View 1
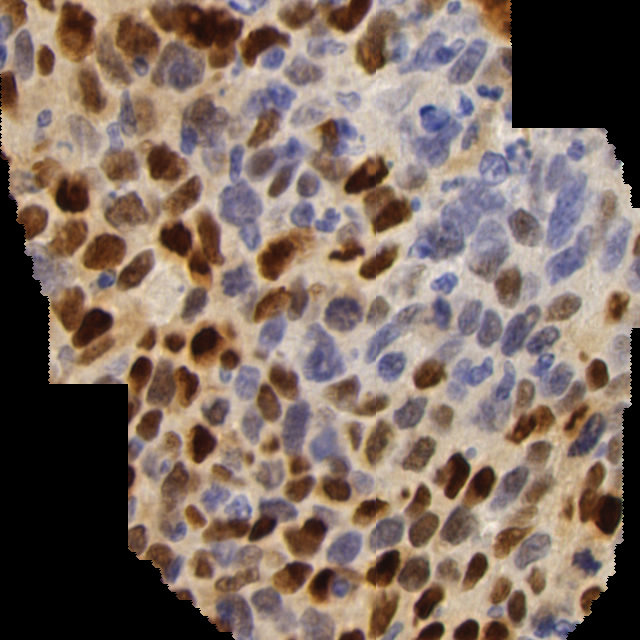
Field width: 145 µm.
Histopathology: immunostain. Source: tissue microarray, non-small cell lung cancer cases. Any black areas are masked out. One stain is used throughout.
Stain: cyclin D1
Tissue: tumor
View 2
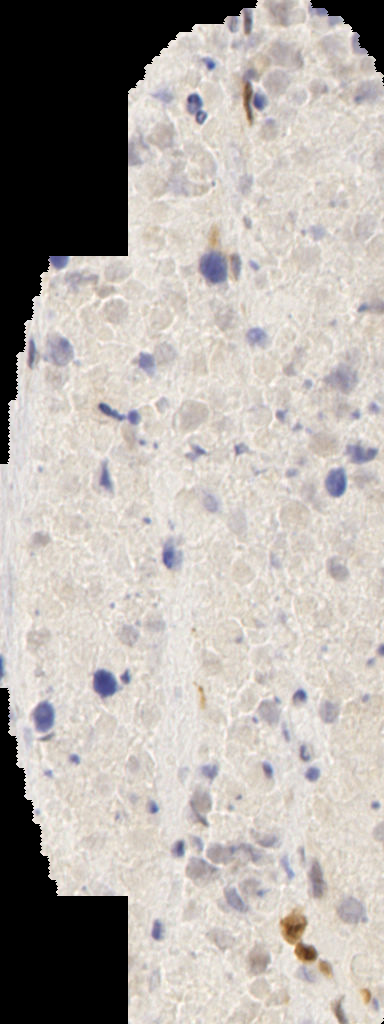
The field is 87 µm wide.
Tissue: necrosis
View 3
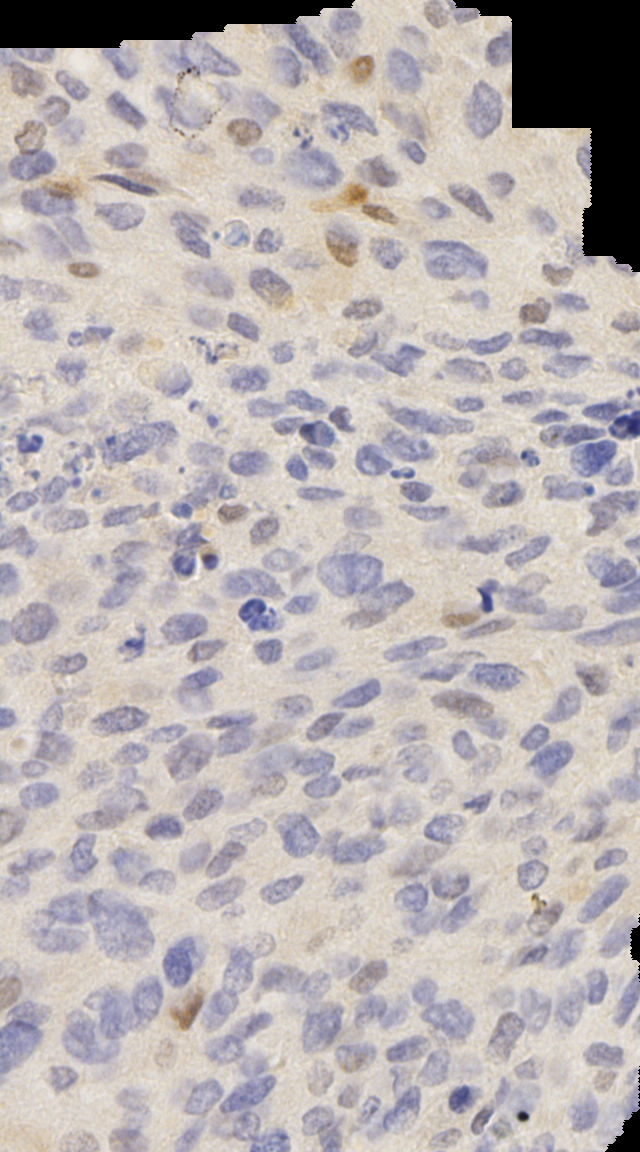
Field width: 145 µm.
Tissue: tumor
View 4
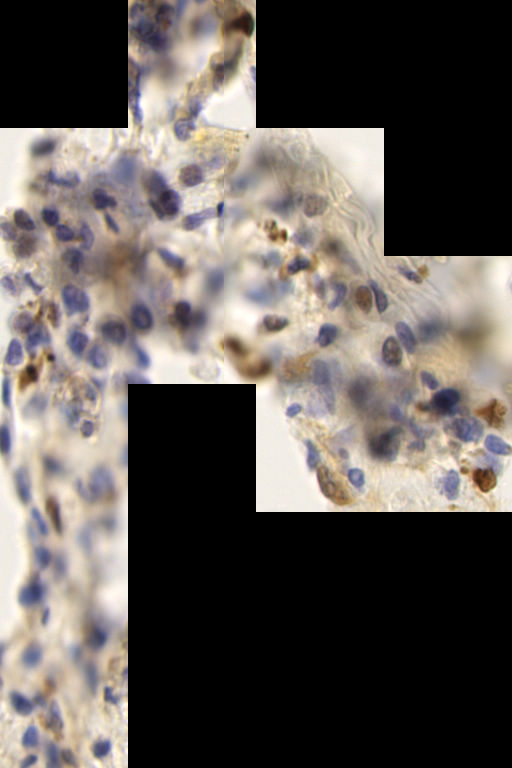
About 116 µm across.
Tissue: alveoli